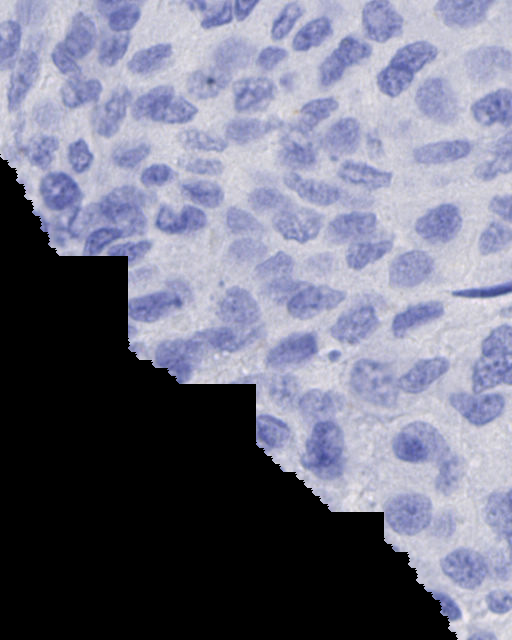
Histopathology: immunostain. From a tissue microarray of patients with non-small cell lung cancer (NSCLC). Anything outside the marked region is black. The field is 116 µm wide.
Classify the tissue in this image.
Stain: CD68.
Tumor cells.